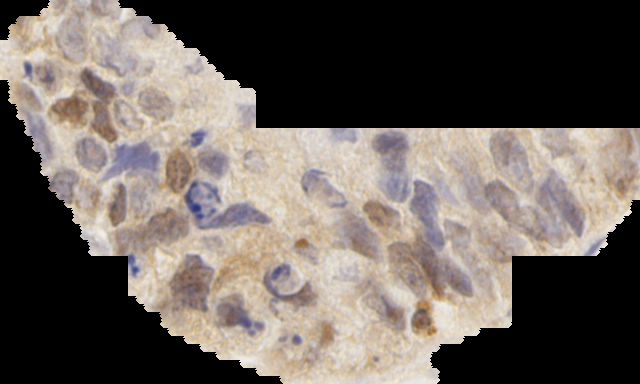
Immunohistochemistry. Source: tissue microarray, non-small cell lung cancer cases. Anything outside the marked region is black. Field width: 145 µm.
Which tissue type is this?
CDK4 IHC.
Tumor cells.